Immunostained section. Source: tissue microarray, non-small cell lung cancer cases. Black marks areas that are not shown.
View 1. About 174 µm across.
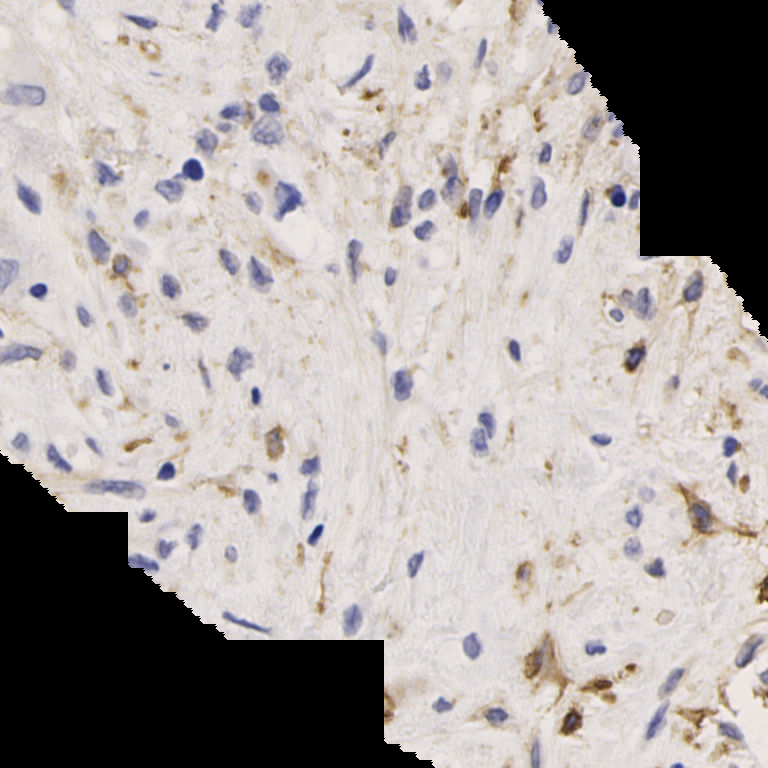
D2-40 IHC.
This field shows stromal tissue.
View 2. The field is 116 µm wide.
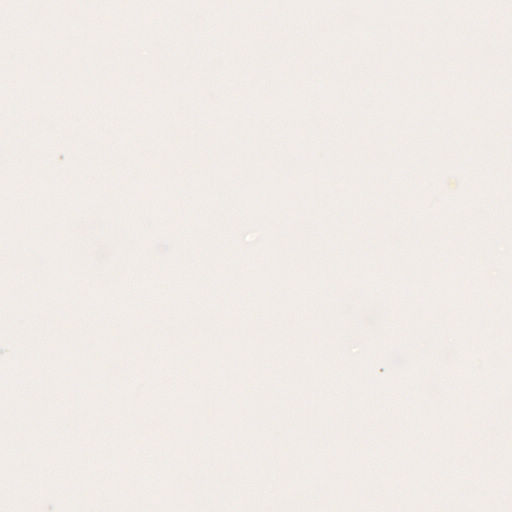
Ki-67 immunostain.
Labeled "background".
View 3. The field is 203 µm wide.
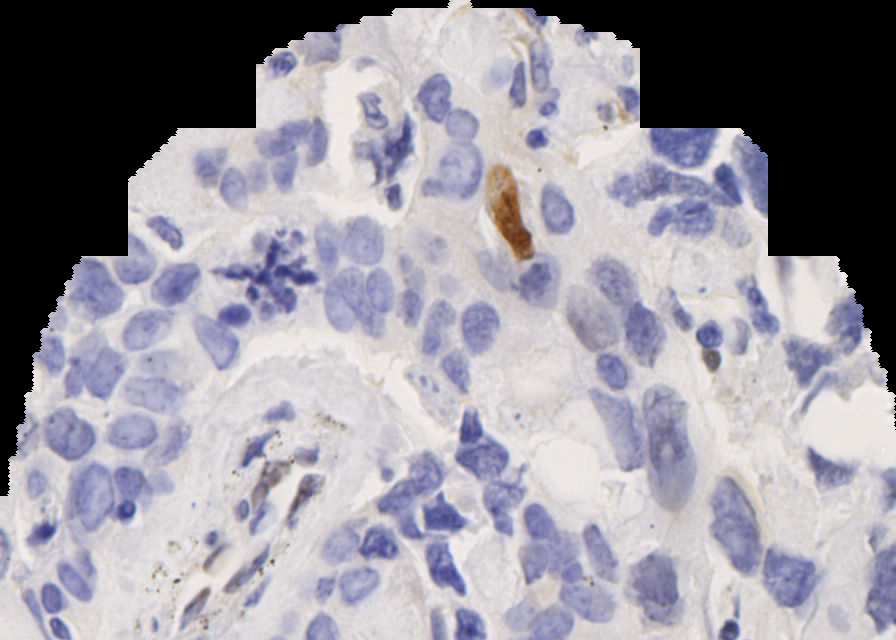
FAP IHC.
The field consists mainly of tumor tissue.
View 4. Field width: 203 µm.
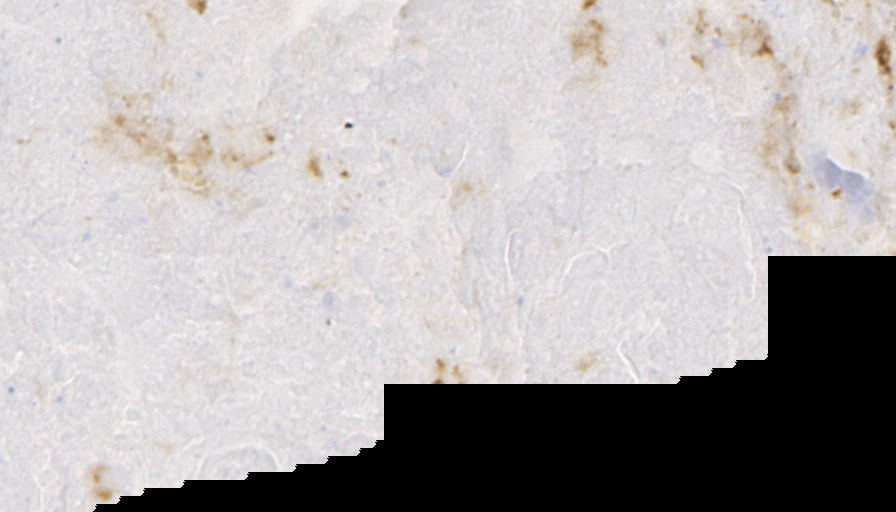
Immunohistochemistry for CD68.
Necrotic tissue.
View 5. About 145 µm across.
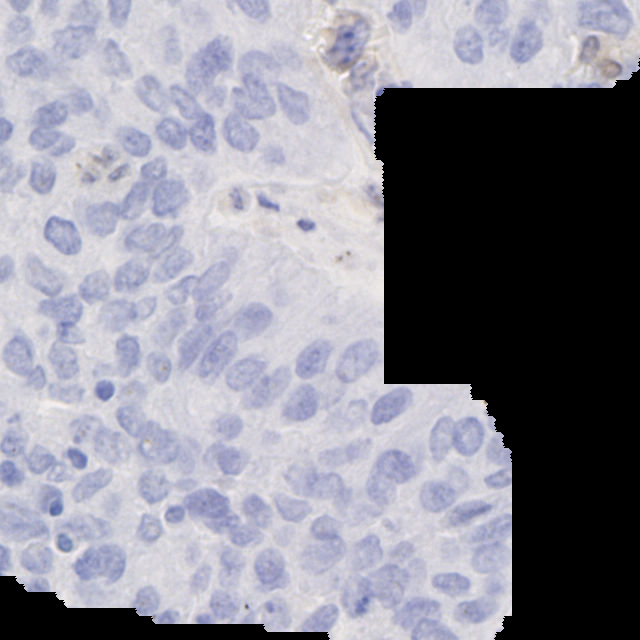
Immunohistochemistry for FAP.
The region was marked as tumor tissue.
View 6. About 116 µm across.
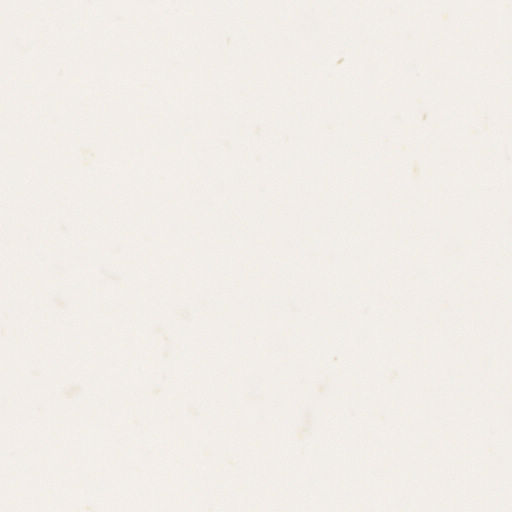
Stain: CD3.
Labeled "background".